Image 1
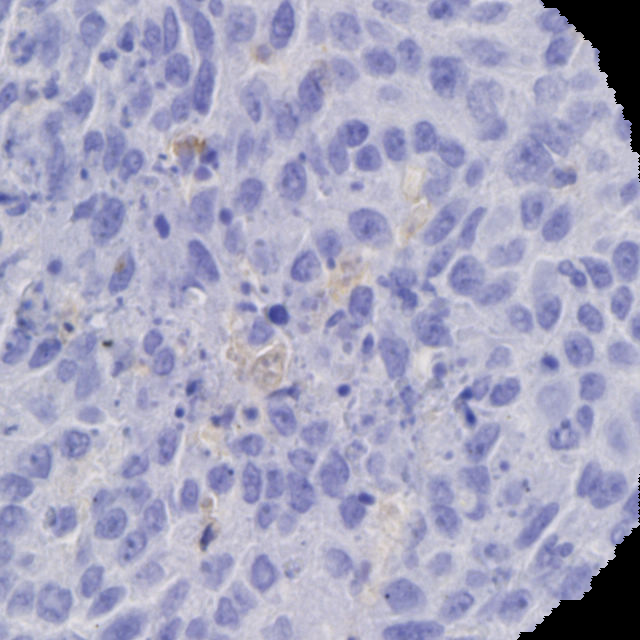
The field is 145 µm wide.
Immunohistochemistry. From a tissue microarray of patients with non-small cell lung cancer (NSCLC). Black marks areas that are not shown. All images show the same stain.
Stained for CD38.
Tumor.
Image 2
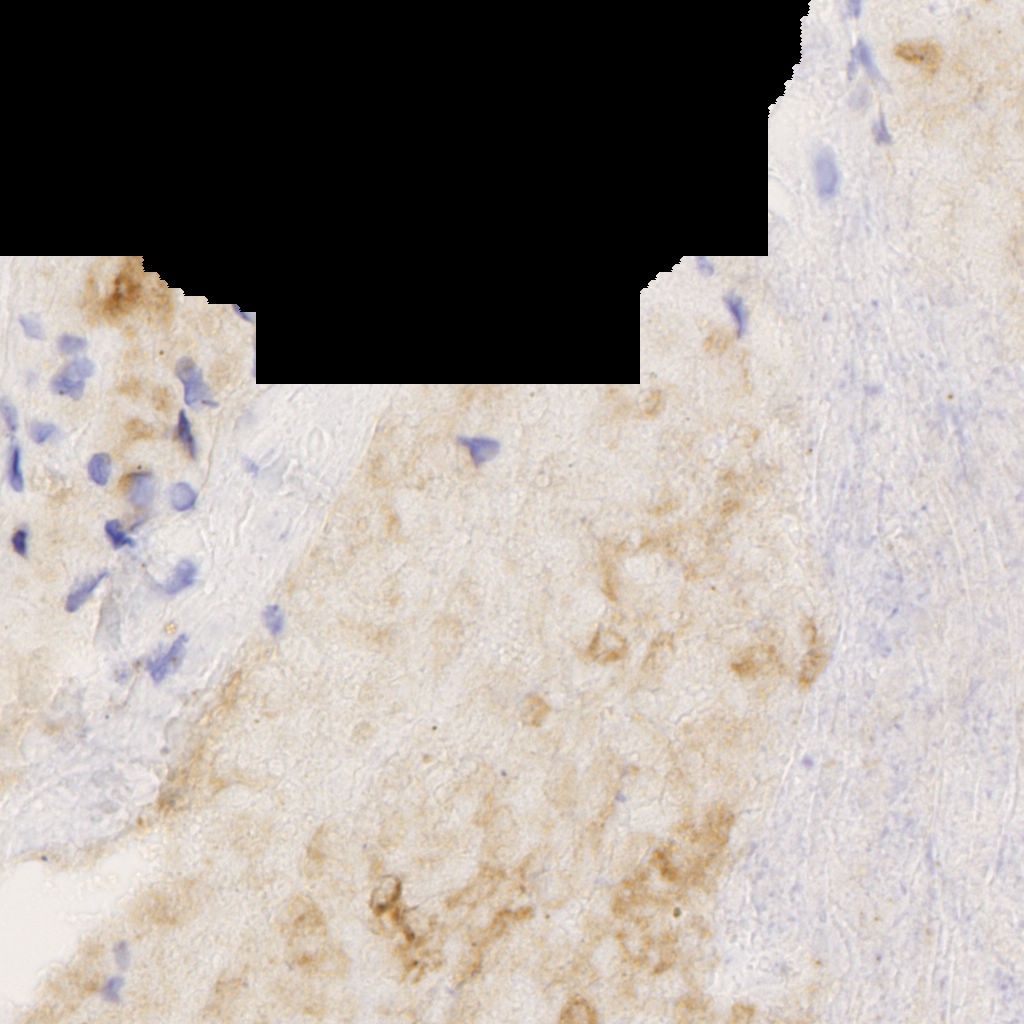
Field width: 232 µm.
Predominantly necrosis.
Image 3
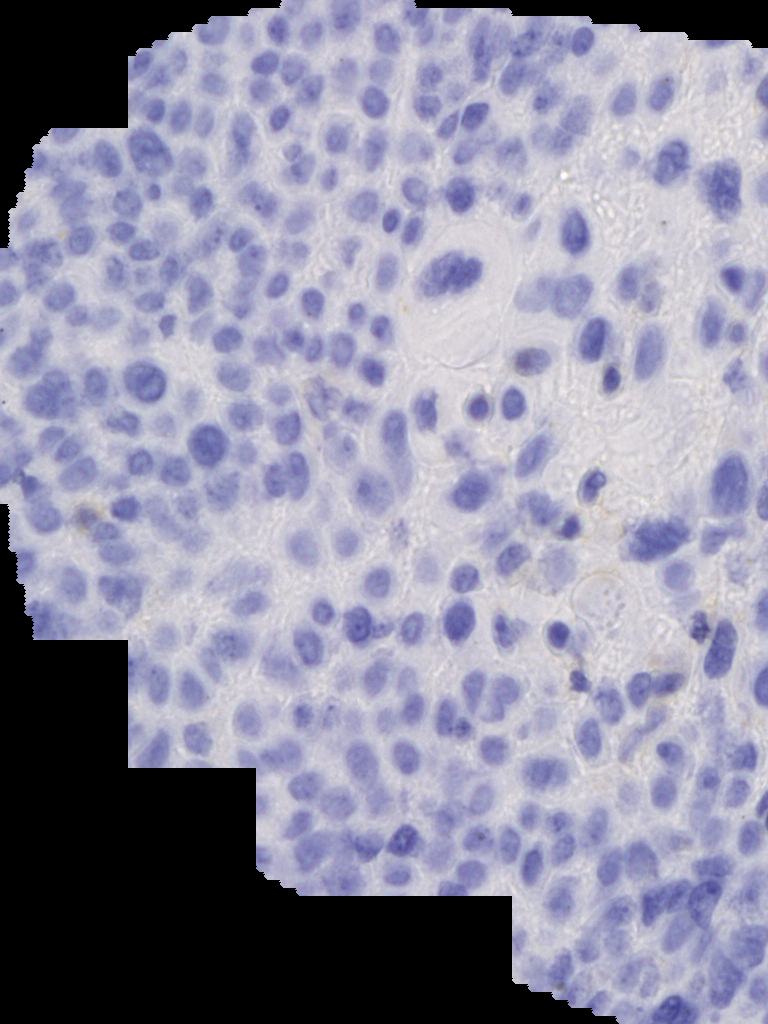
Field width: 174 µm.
This field shows tumor.